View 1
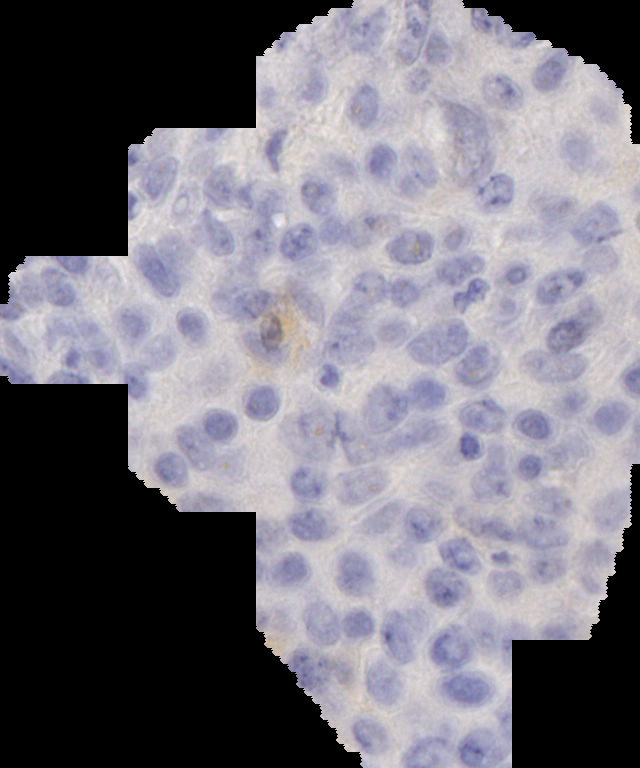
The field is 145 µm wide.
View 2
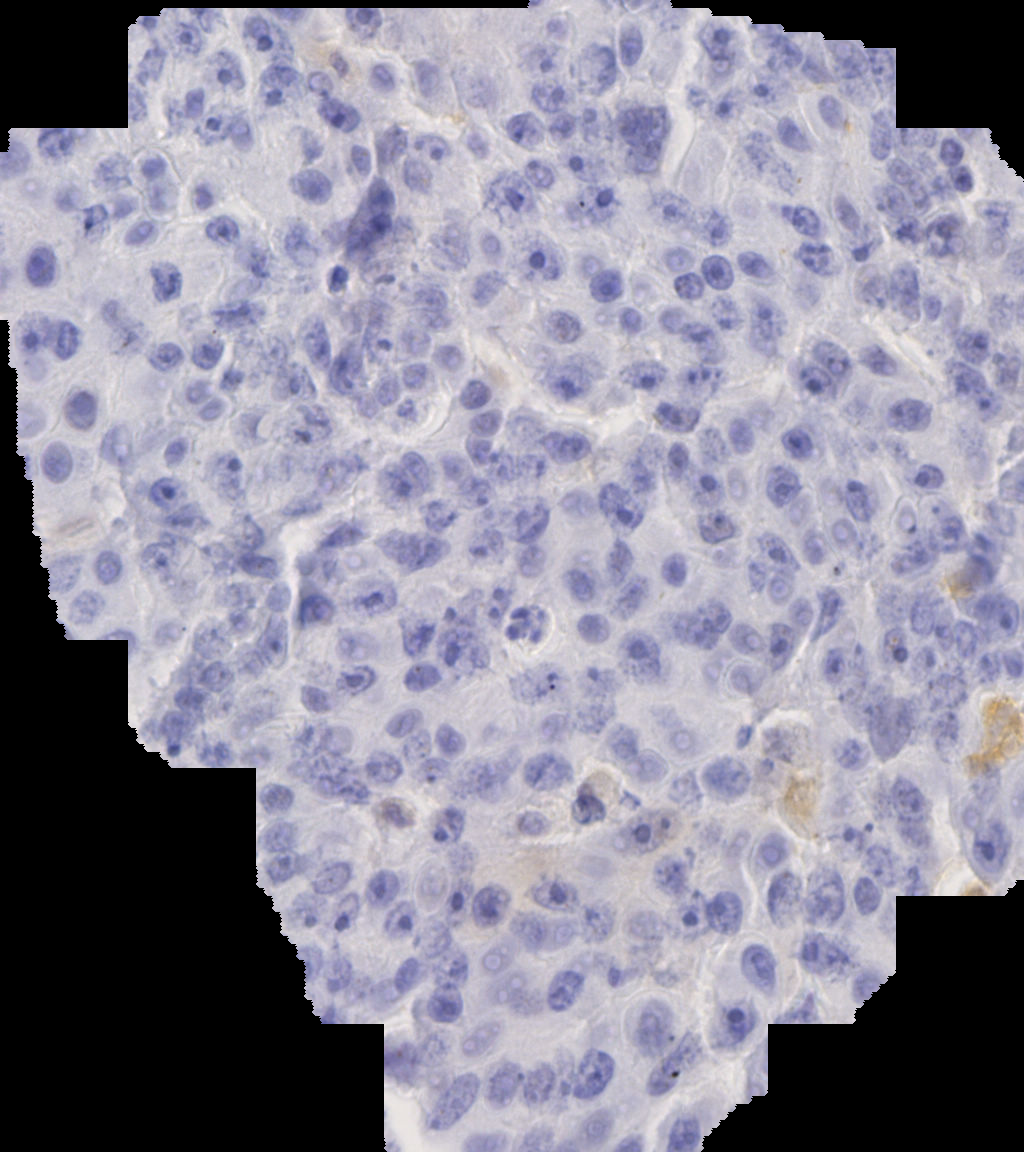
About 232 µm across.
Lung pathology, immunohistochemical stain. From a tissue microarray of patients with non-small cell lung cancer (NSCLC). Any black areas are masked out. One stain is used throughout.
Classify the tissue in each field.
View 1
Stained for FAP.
Tumor cells.
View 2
Tumor cells.